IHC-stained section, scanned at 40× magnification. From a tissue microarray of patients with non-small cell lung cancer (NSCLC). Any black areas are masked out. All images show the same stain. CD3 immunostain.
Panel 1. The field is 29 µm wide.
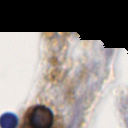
This field shows alveolar tissue.
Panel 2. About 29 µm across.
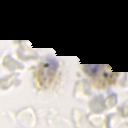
Alveolar tissue.
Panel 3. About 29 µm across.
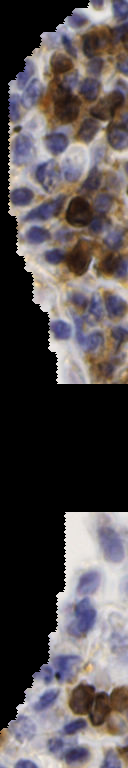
Predominantly immune cells.
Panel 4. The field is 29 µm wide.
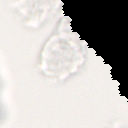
The field consists mainly of necrotic tissue.